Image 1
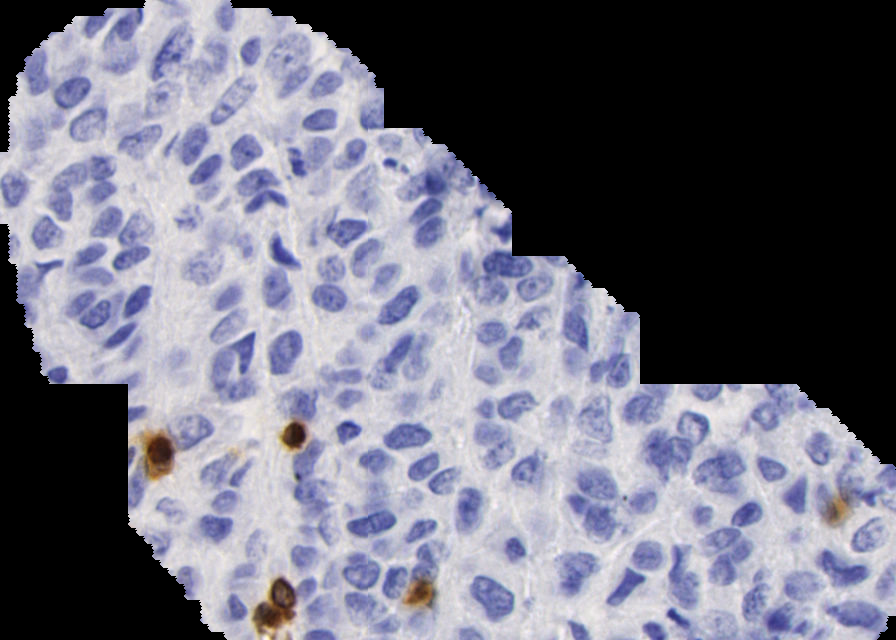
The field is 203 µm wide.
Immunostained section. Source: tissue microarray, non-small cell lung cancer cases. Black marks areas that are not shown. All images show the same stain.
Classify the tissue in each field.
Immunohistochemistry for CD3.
Tumor tissue.
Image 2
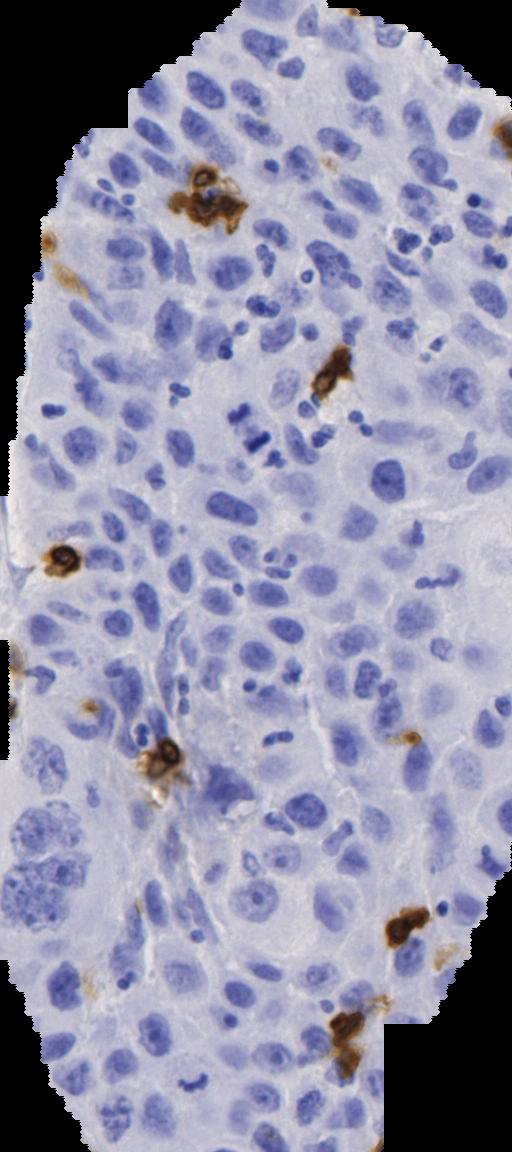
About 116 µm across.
Tumor tissue.